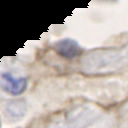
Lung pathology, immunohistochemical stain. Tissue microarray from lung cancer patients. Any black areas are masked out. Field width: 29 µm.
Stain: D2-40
Tissue: alveoli